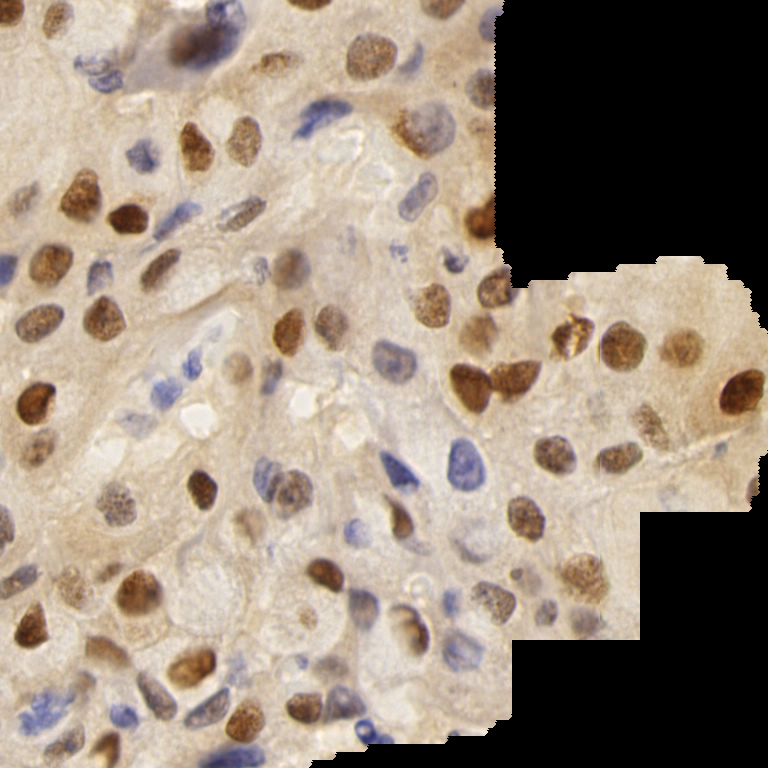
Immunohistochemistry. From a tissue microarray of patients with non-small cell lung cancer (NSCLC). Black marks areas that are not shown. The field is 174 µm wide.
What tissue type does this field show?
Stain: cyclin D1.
Tumor cells.